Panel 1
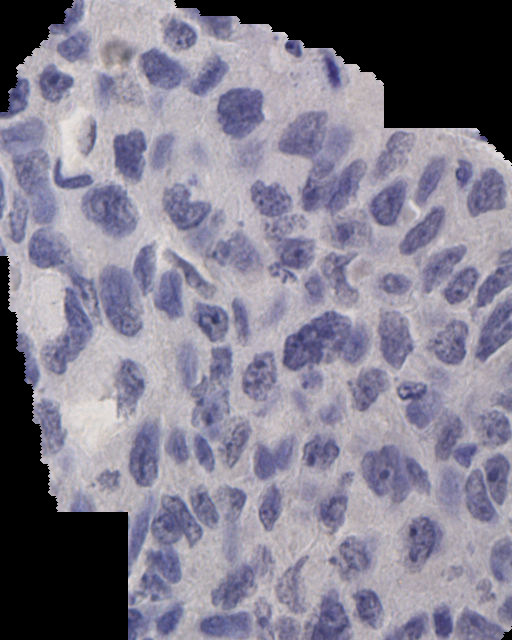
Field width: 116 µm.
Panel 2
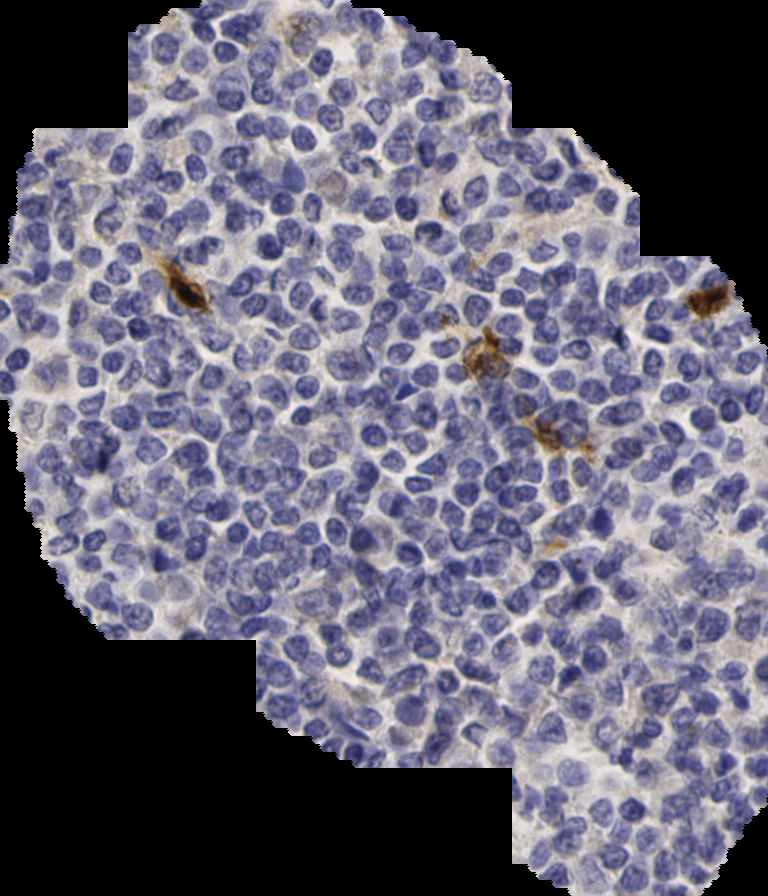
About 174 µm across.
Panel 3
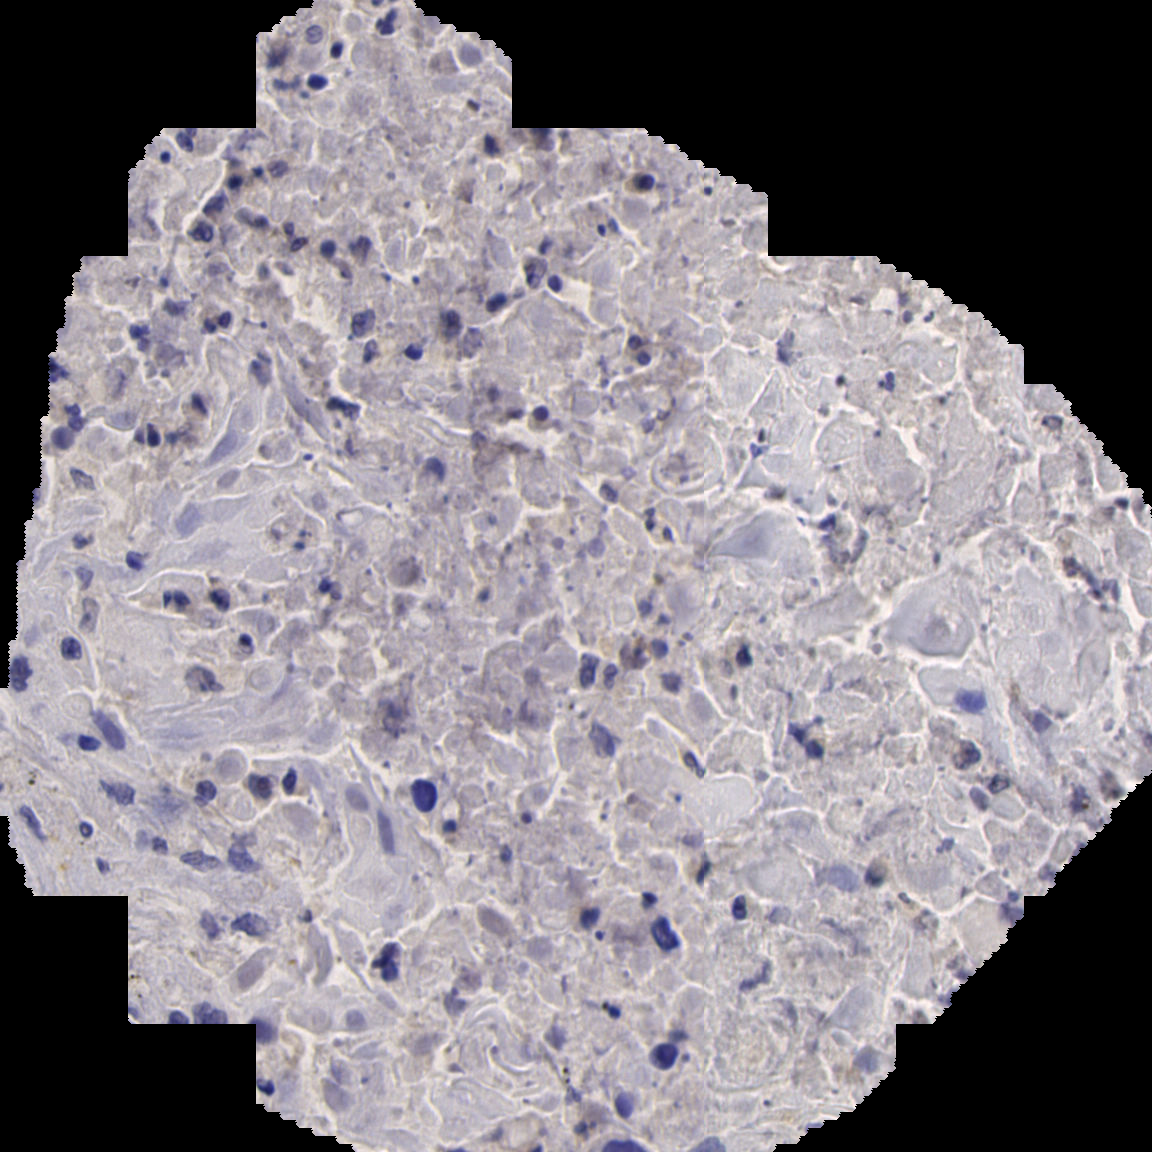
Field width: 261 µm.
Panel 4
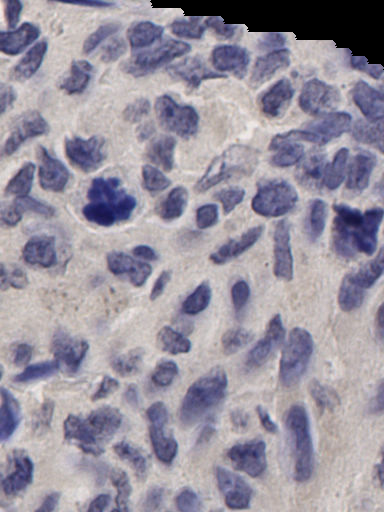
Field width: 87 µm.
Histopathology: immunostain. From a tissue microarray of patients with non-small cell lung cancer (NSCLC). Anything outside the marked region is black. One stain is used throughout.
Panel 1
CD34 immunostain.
Tumor tissue.
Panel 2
This field shows immune cells.
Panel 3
Predominantly necrosis.
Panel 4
The field consists mainly of tumor tissue.